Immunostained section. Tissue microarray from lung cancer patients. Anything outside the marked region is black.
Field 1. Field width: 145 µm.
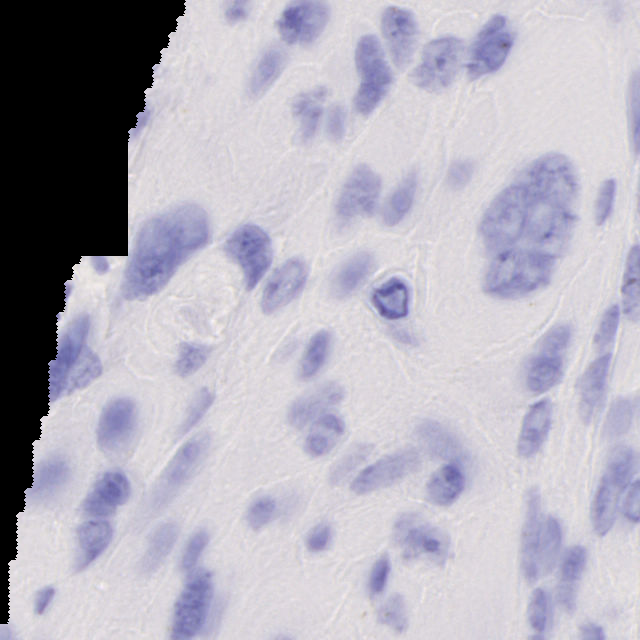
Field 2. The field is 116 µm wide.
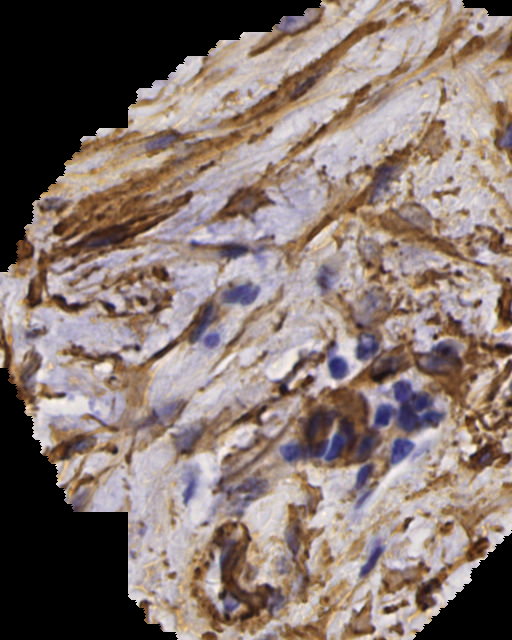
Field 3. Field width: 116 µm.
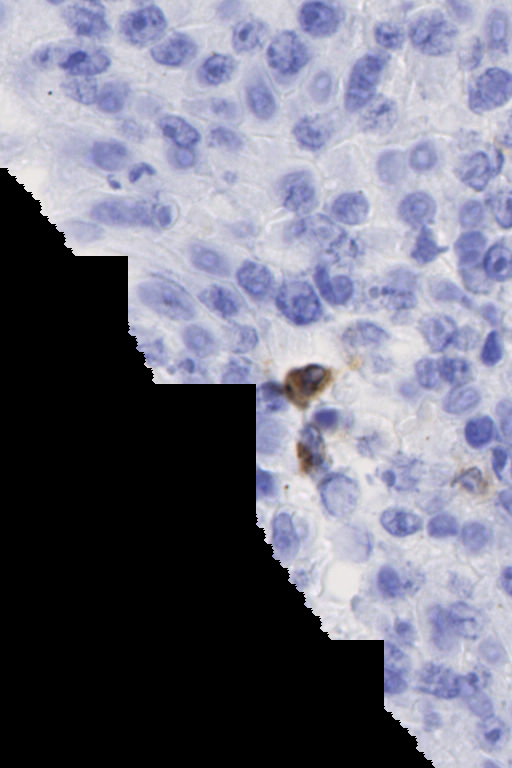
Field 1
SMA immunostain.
Tumor tissue.
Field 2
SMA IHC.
Predominantly stromal tissue.
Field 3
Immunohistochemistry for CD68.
The field consists mainly of tumor tissue.